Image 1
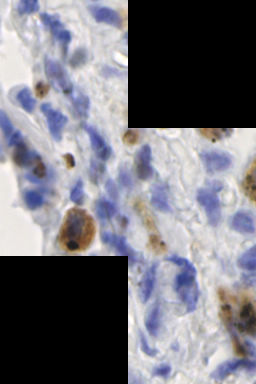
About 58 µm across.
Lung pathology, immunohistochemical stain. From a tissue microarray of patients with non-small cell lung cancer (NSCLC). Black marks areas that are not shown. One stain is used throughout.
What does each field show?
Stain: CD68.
Alveolar tissue.
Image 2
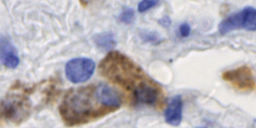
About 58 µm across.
Alveolar tissue.
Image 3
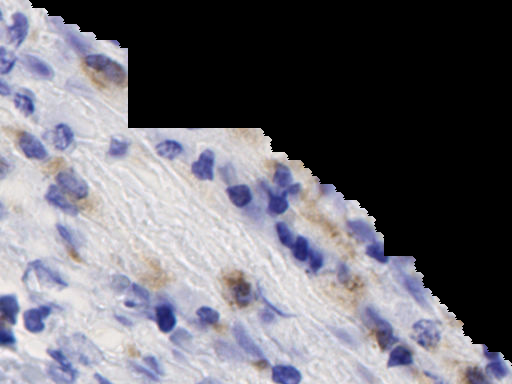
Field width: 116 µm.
Stroma.